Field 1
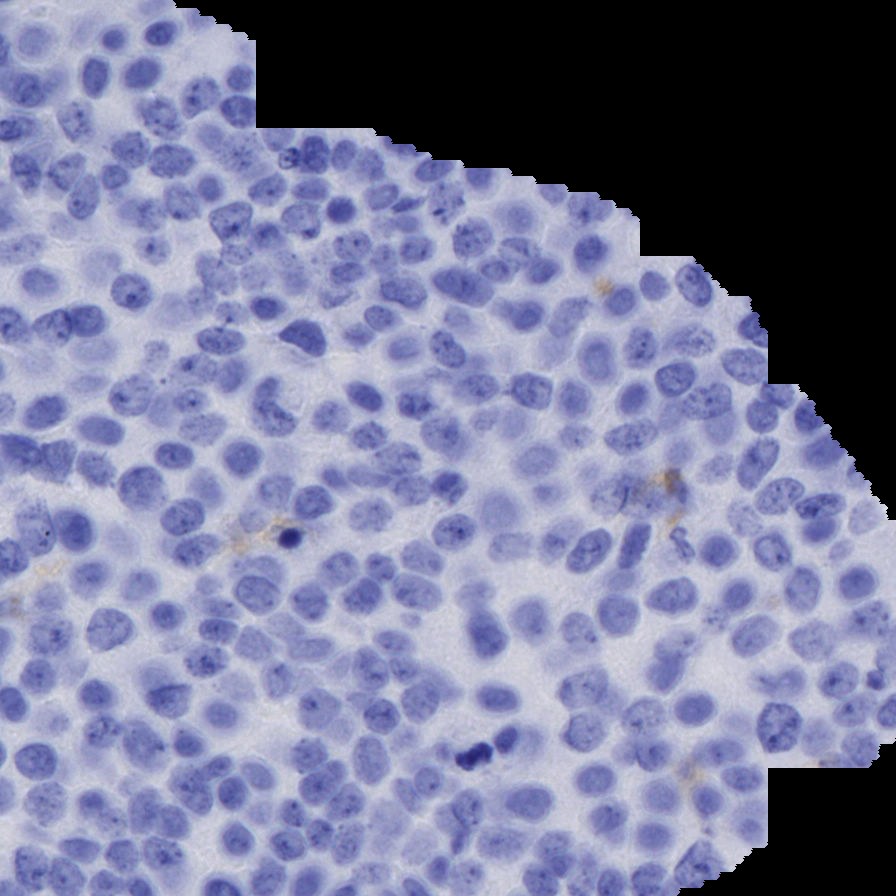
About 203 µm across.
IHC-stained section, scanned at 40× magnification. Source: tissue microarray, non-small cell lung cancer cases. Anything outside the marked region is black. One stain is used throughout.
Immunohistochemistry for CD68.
Tissue type: tumor tissue.
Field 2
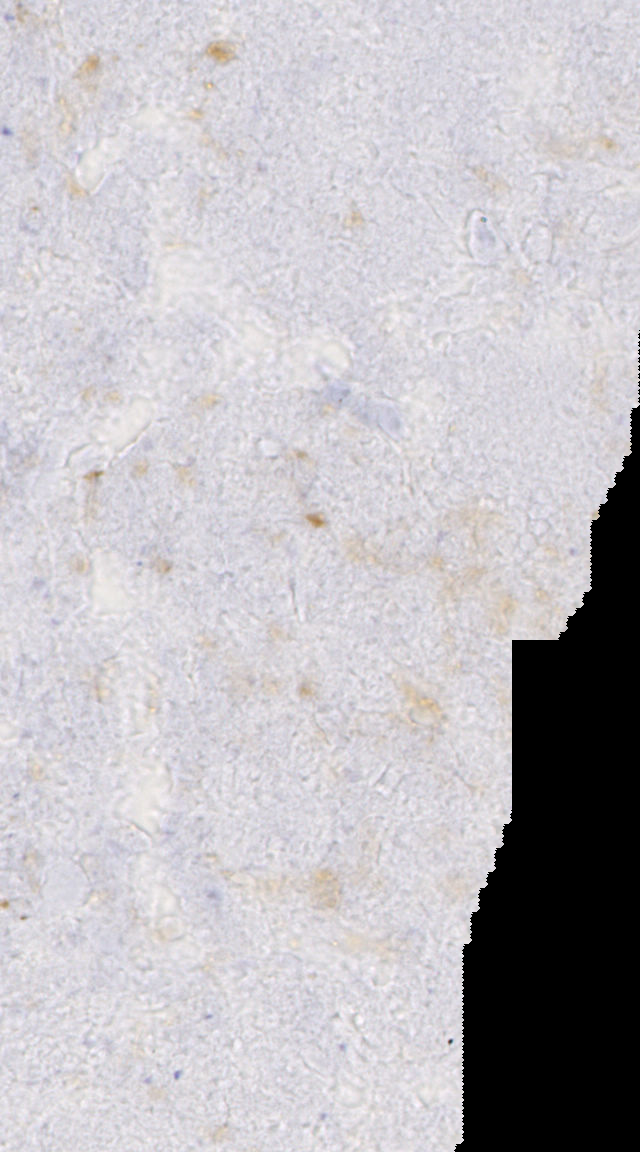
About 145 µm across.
The field consists mainly of necrotic tissue.
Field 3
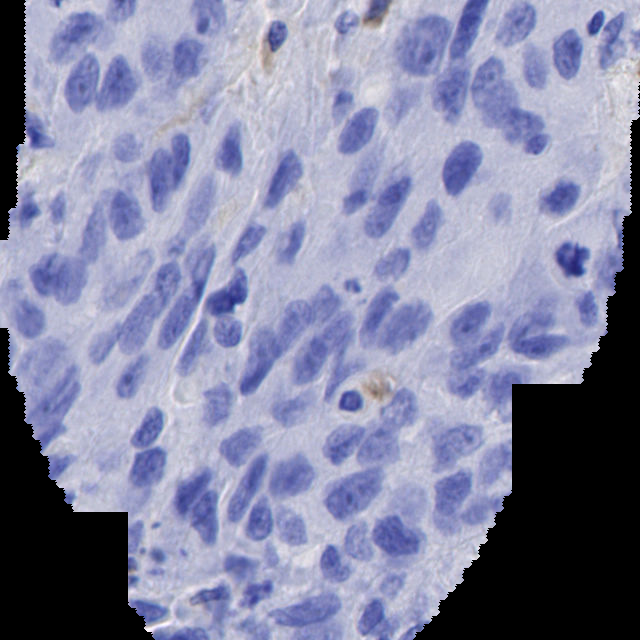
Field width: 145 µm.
Tumor tissue.
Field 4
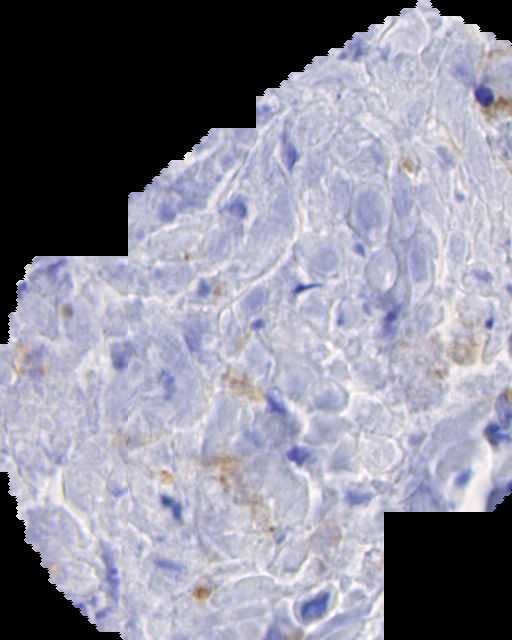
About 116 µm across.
Tissue type: necrotic tissue.